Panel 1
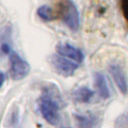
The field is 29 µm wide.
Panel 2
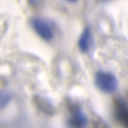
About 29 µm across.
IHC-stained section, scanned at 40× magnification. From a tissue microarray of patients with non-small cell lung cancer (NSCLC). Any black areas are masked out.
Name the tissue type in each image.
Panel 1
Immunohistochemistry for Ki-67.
Alveolar tissue.
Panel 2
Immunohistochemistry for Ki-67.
Alveolar tissue.